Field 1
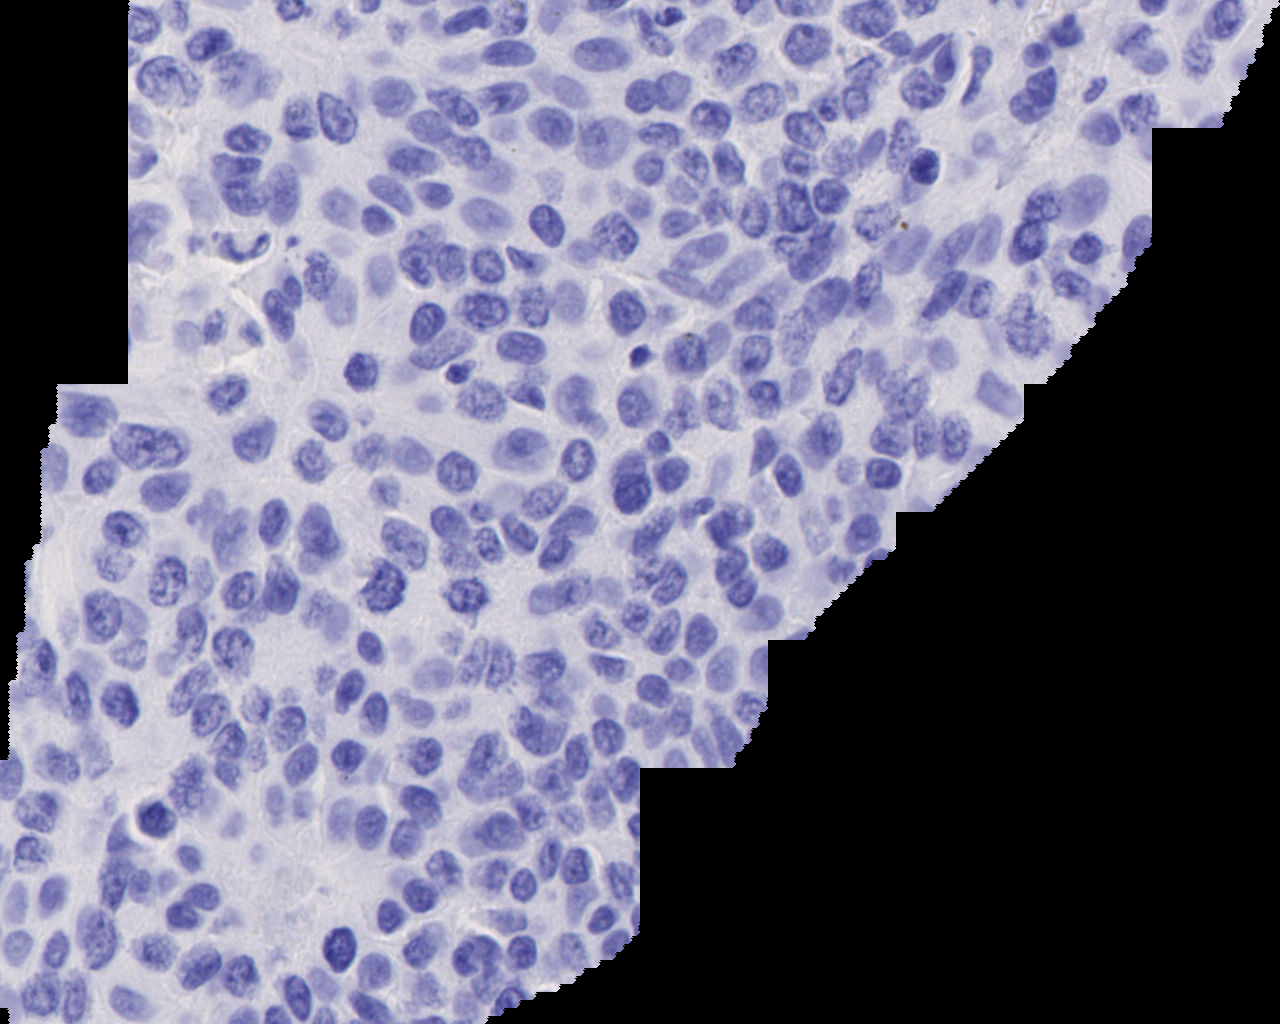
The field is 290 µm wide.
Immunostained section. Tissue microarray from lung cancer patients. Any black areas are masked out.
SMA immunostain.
Tissue type: tumor.
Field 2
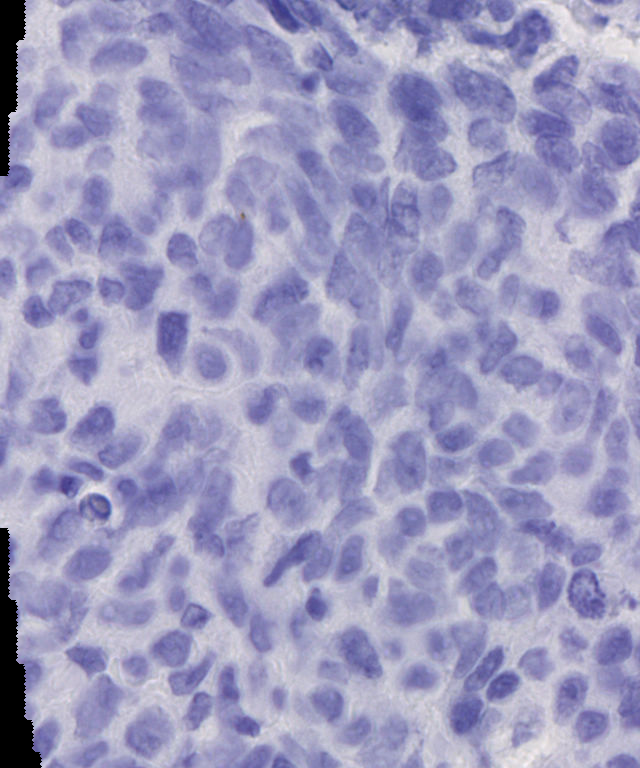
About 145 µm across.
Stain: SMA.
Tumor.
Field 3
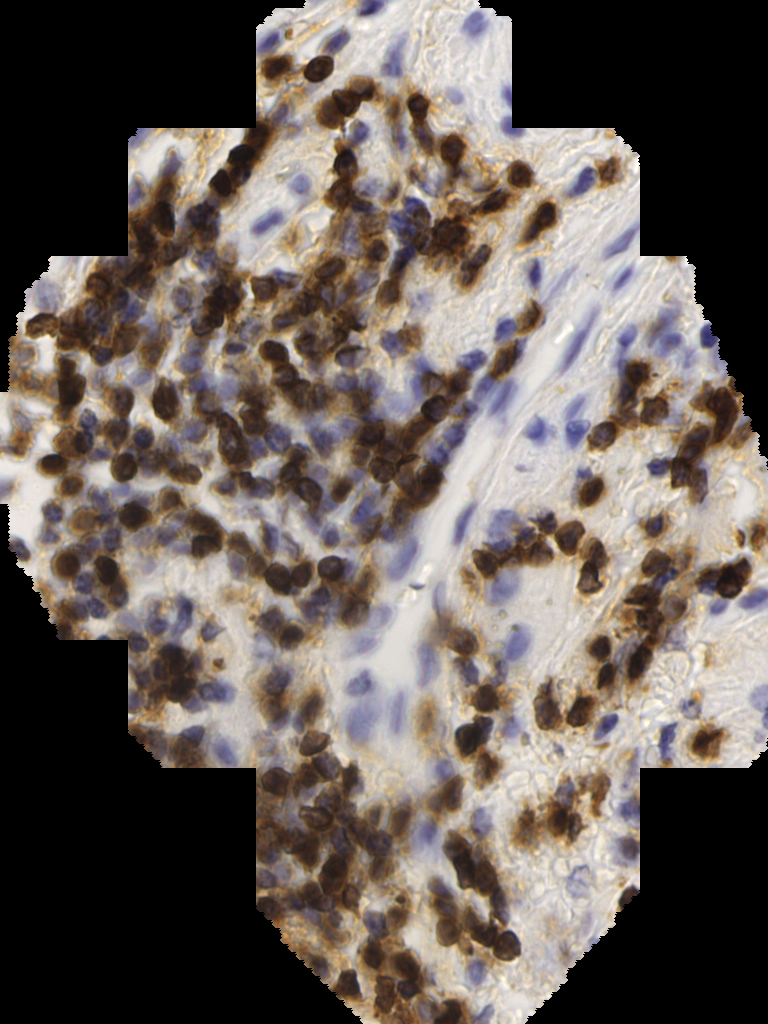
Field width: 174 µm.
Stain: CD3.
This field shows immune cells.